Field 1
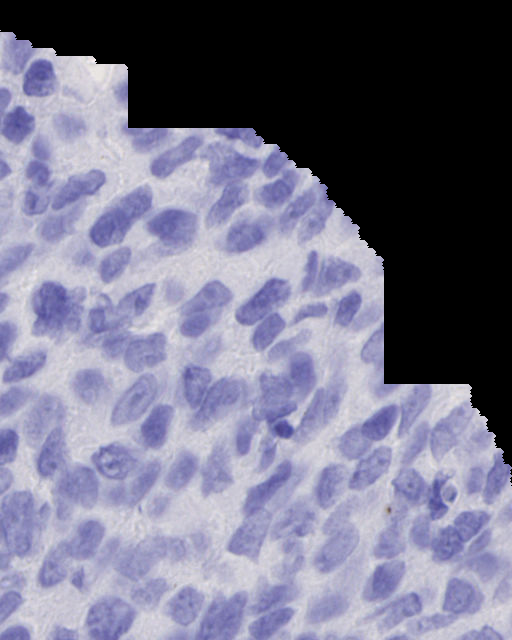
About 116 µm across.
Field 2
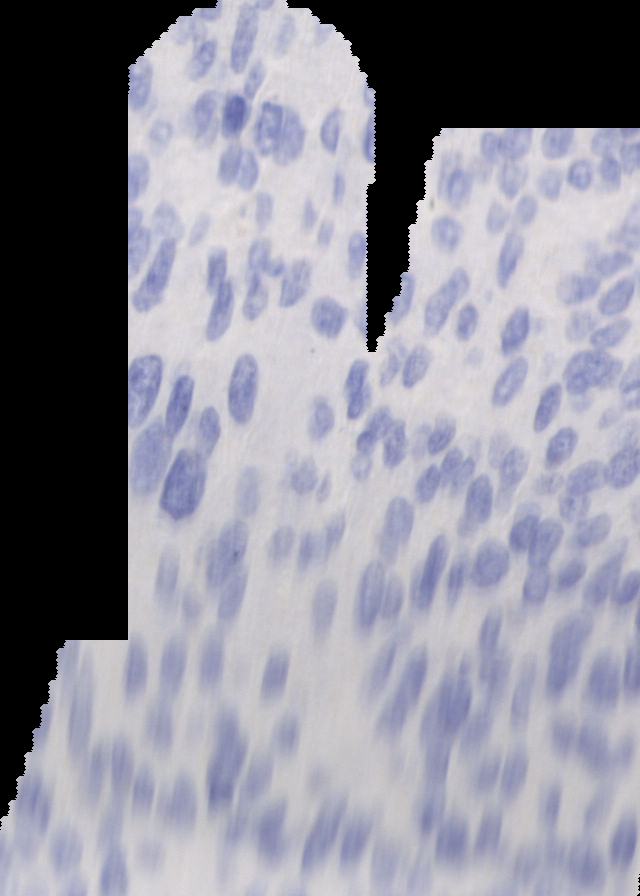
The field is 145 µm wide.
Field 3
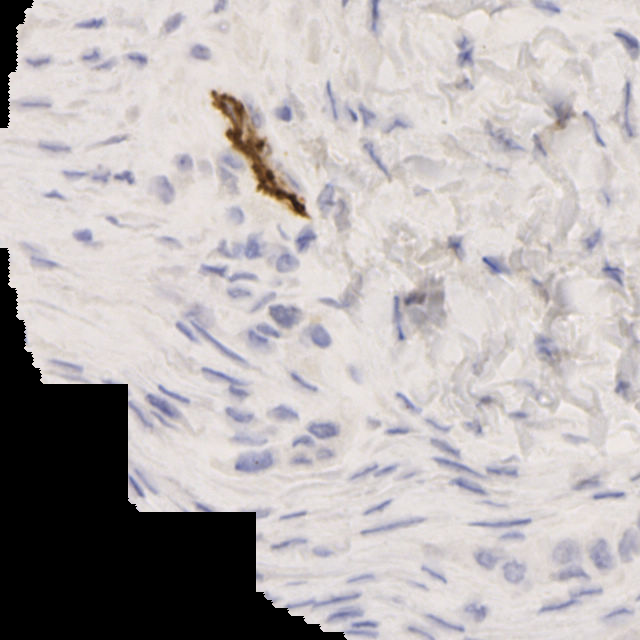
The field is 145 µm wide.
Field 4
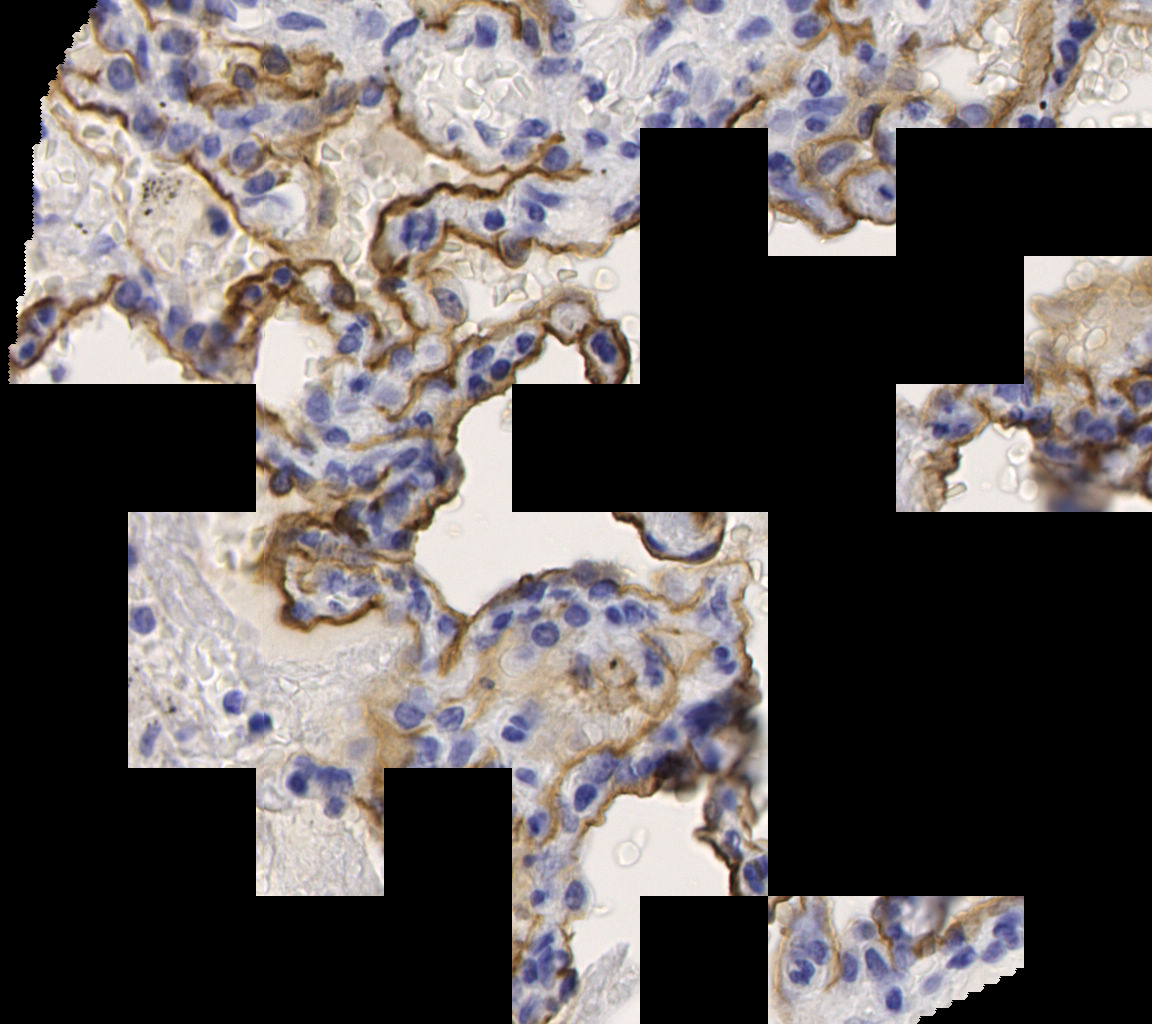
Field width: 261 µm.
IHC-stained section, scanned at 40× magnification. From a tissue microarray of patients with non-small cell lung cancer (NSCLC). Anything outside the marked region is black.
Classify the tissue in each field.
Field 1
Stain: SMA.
Tumor cells.
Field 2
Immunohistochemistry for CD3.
Tumor cells.
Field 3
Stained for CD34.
Stroma.
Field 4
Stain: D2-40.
Alveoli.